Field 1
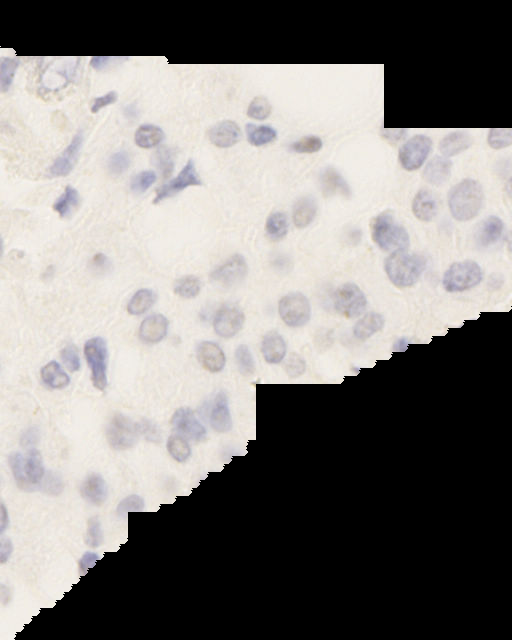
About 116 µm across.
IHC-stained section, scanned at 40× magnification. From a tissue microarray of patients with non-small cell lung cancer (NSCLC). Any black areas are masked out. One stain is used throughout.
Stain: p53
Tissue: tumor
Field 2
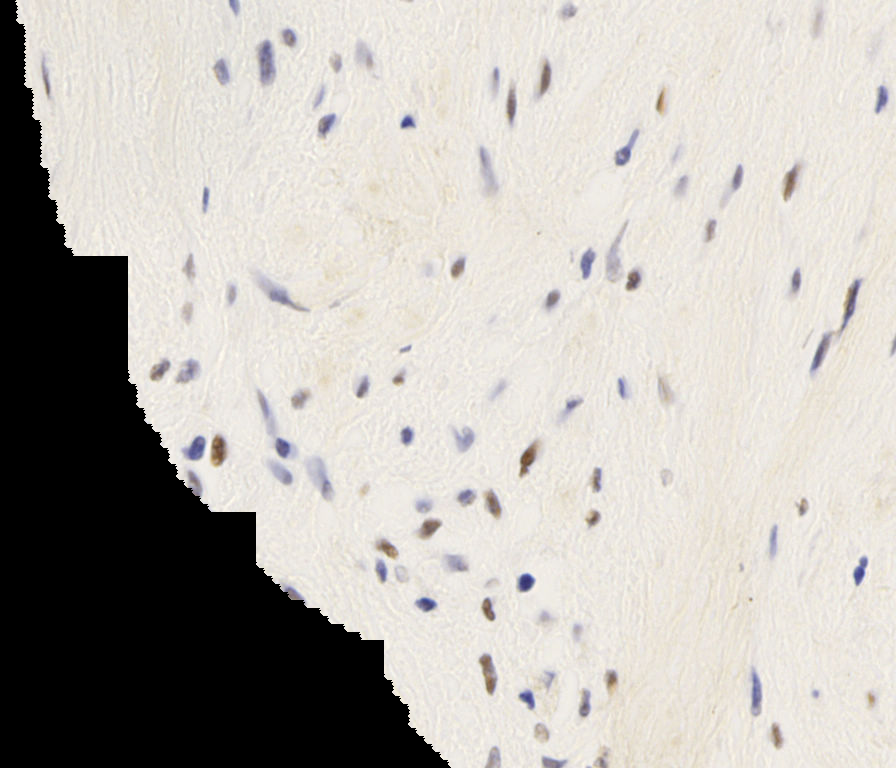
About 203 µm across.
Tissue: stroma
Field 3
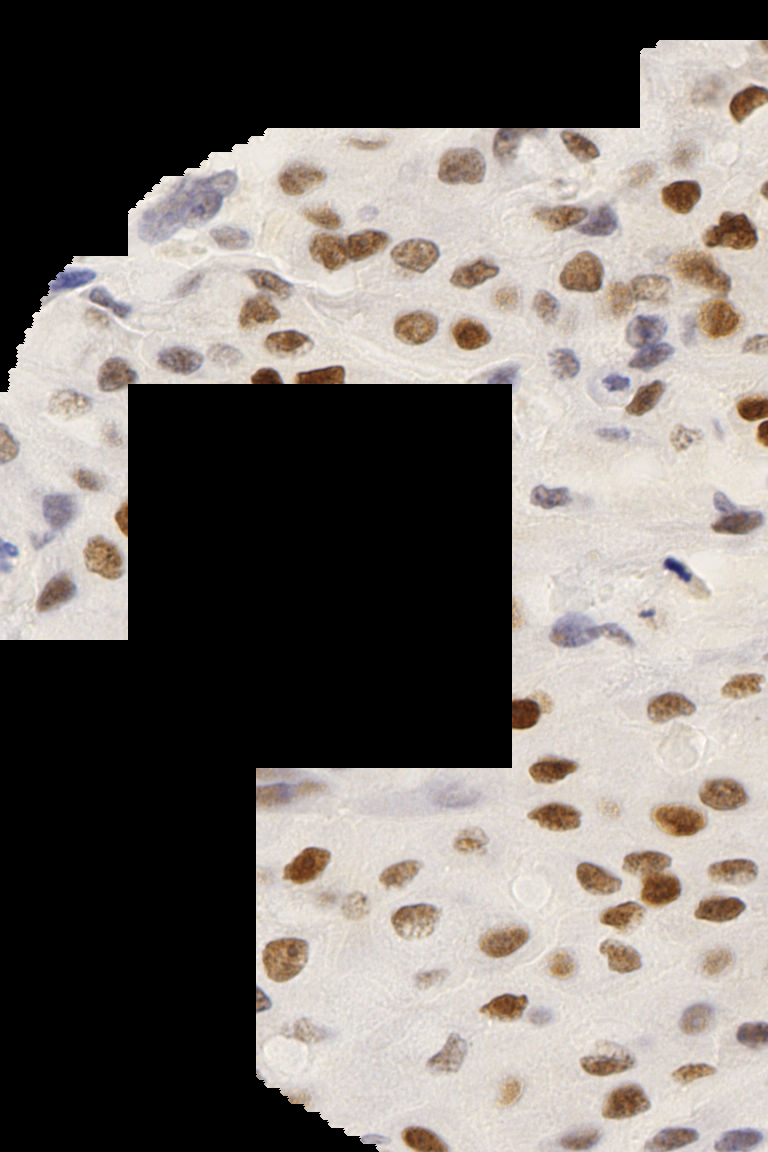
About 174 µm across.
Tissue: tumor